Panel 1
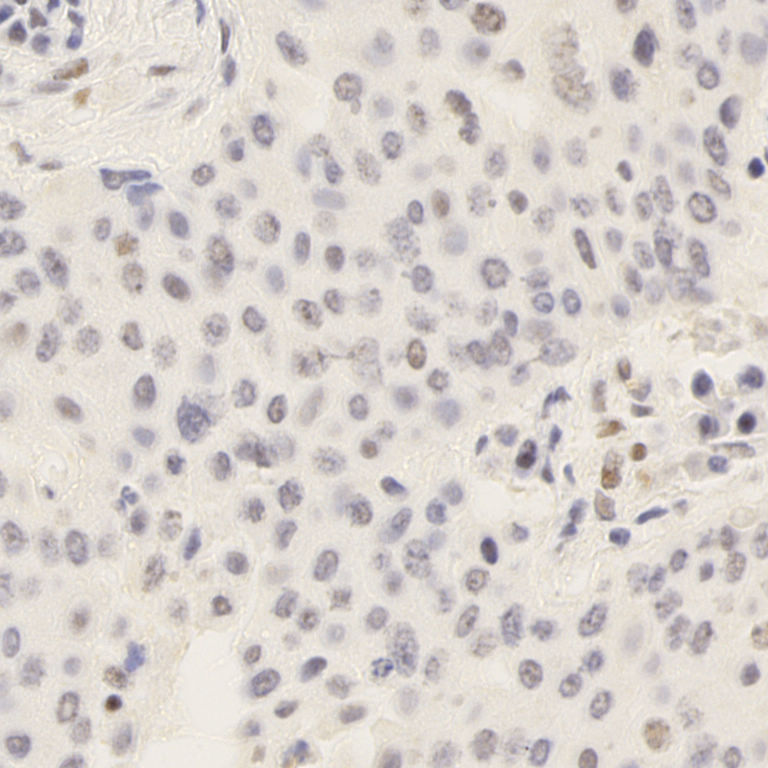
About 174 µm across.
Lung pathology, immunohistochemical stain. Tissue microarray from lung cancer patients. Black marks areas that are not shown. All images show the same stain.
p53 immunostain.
Predominantly tumor cells.
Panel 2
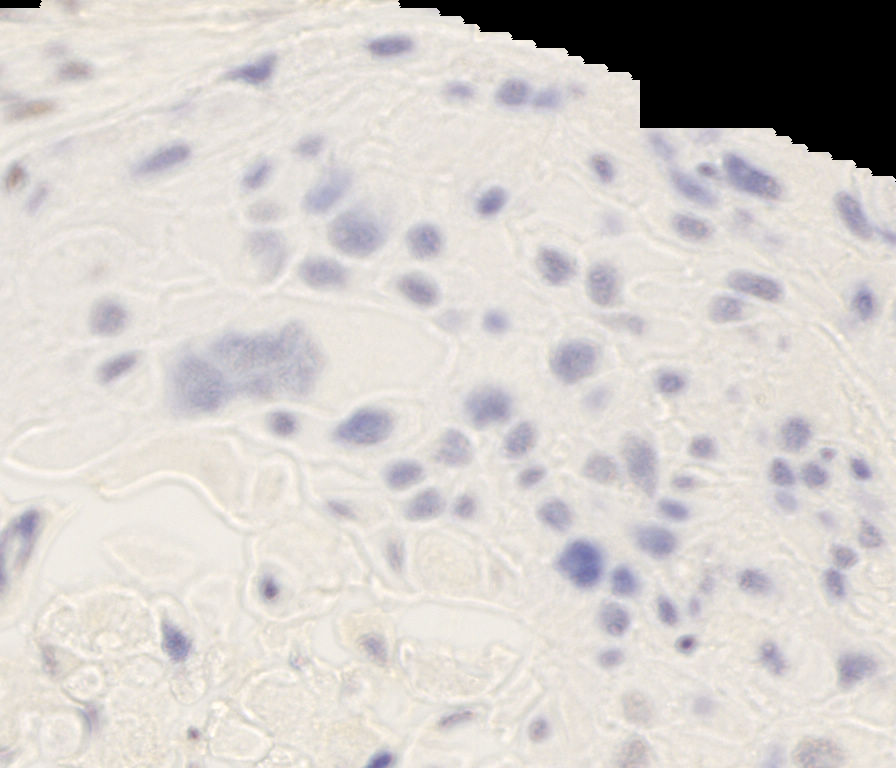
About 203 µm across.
The region was marked as tumor cells.